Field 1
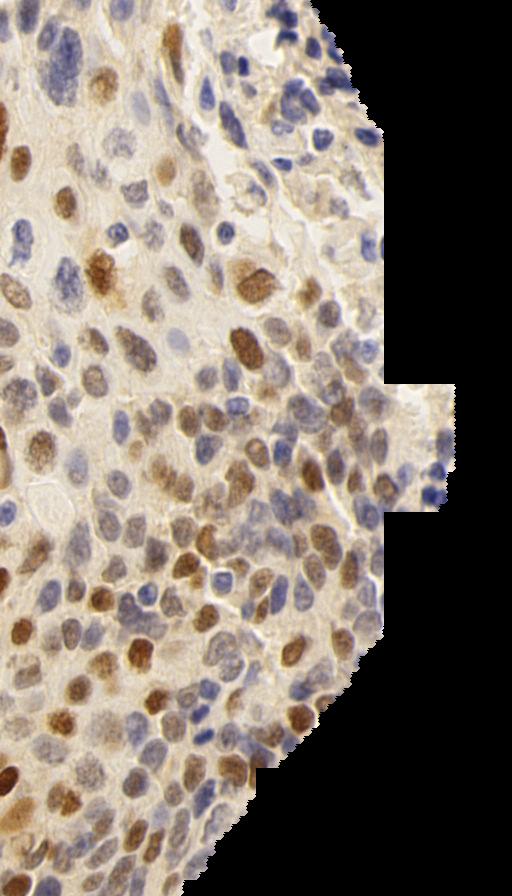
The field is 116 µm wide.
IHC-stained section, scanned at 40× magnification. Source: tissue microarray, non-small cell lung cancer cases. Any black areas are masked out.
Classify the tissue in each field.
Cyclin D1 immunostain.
Tumor.
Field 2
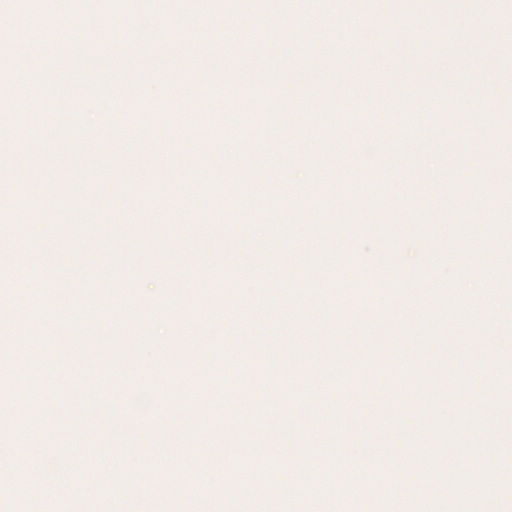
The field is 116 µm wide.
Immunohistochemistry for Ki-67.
Background.
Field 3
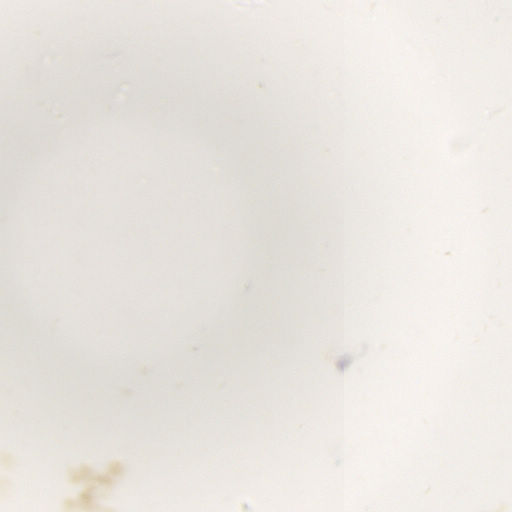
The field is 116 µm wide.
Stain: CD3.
Background.